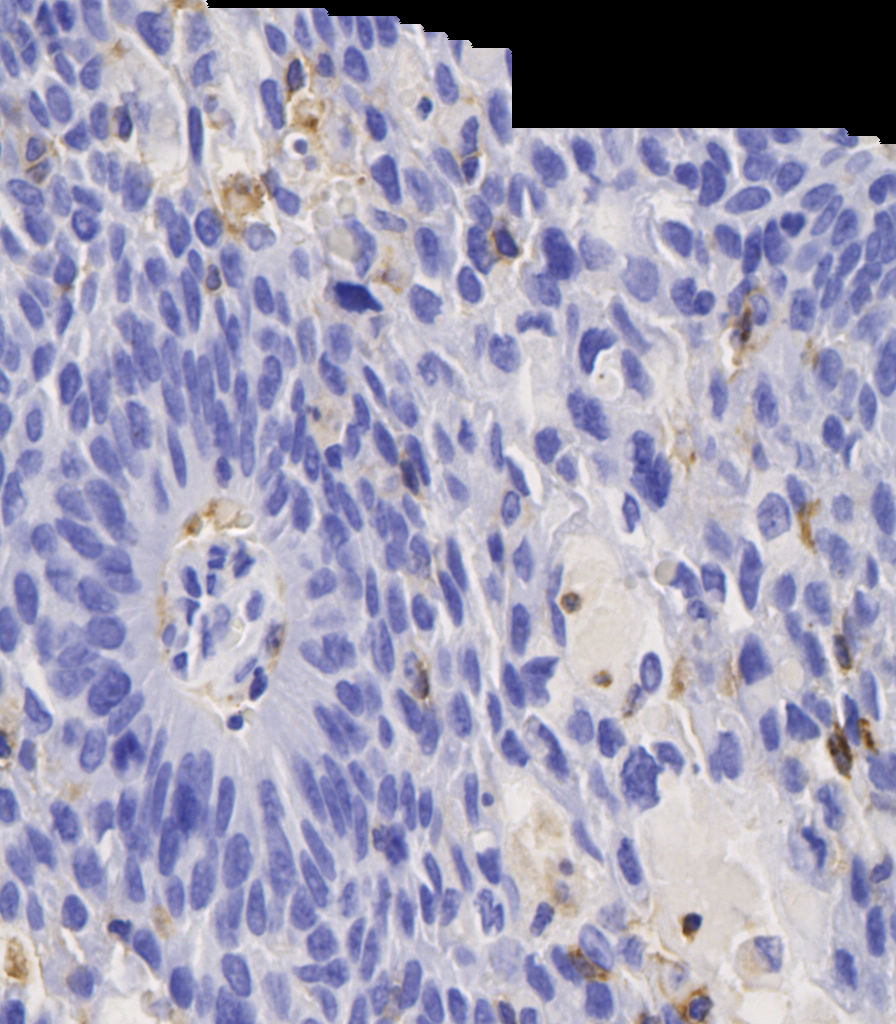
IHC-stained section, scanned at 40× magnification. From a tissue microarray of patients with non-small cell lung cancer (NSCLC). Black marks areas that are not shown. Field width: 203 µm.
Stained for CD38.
Tissue type: tumor cells.